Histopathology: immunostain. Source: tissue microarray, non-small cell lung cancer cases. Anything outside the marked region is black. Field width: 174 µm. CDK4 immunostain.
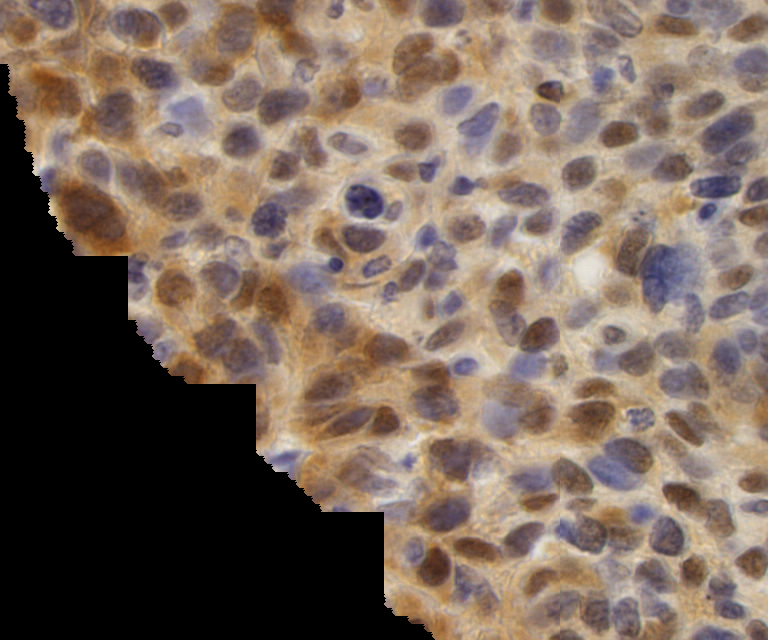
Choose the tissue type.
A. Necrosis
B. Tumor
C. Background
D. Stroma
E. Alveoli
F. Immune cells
B. Tumor